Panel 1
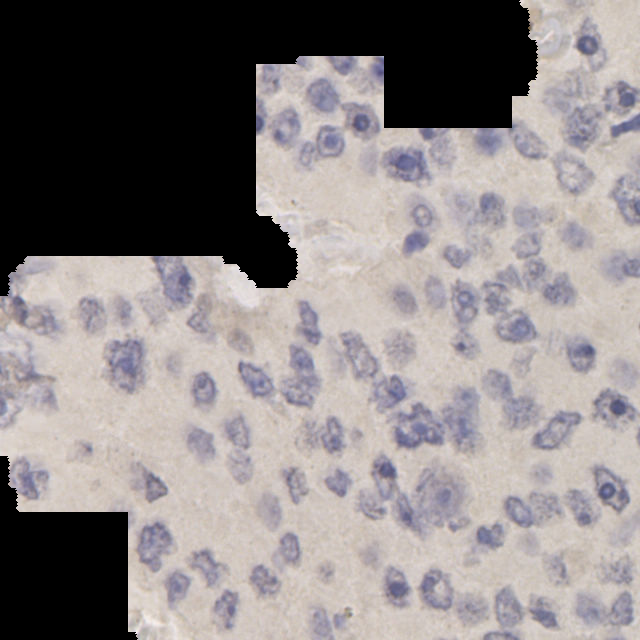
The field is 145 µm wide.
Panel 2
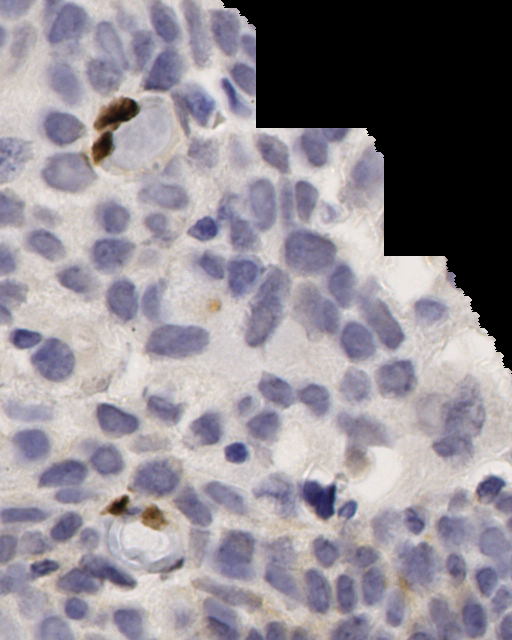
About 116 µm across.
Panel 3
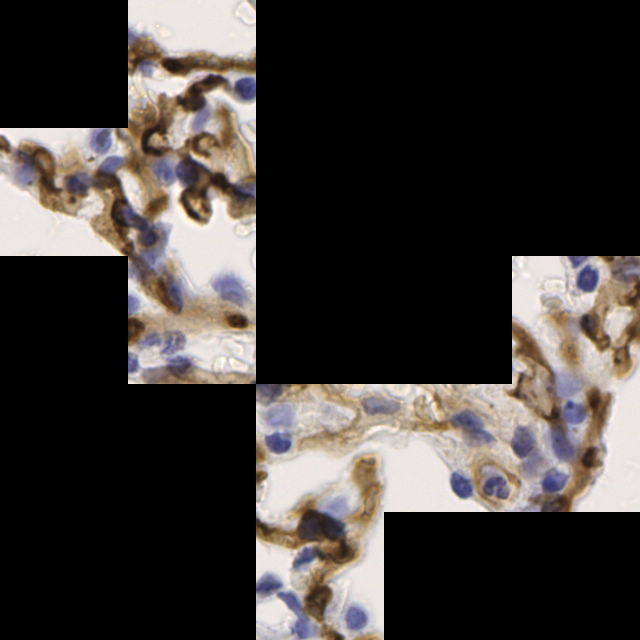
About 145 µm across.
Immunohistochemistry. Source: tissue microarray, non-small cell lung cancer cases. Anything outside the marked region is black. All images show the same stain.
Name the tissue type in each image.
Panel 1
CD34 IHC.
Tumor.
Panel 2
Tumor.
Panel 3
Alveoli.